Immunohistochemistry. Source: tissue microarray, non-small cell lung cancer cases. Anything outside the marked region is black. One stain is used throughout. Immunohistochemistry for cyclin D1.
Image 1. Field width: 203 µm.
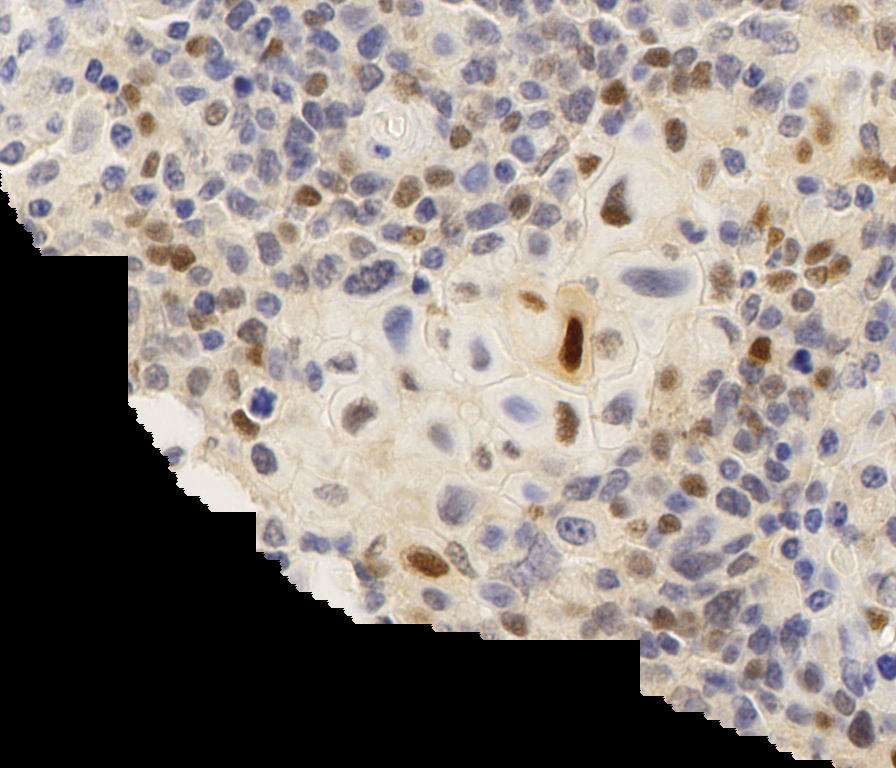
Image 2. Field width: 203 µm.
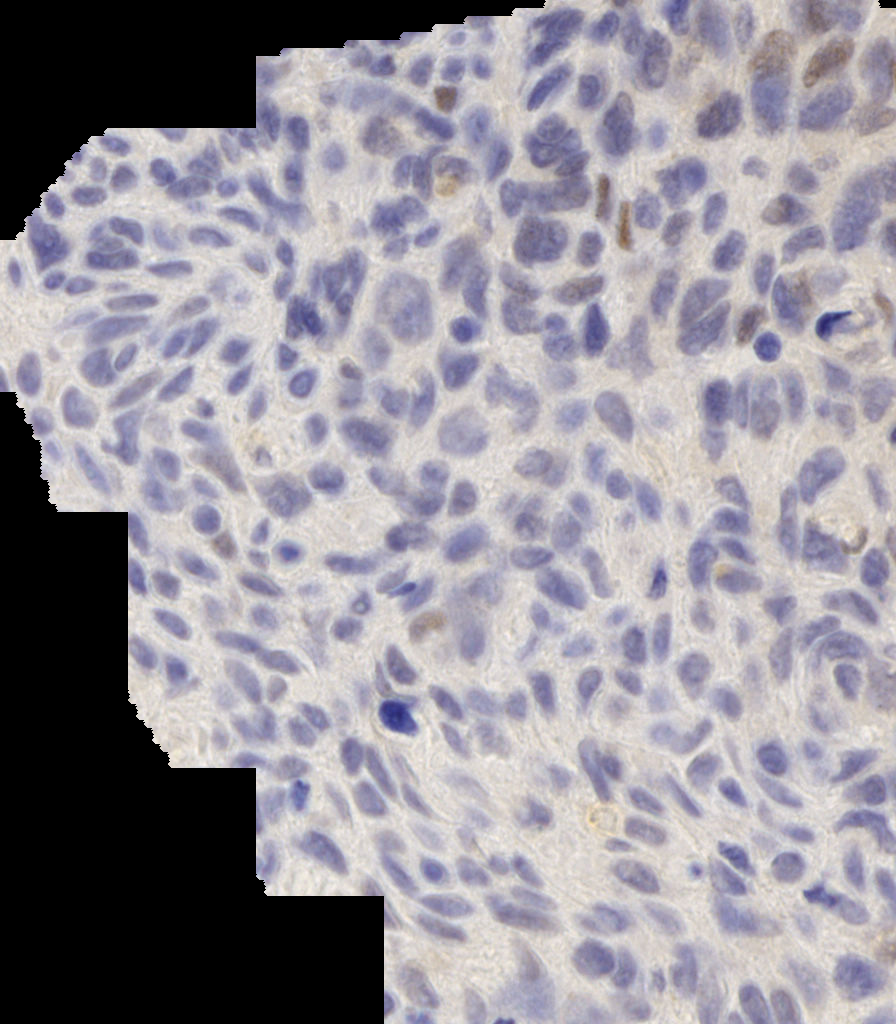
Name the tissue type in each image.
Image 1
Tumor cells.
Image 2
Tumor cells.